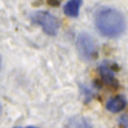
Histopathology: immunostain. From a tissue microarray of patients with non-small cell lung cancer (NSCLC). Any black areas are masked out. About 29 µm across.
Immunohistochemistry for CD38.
Tissue type: alveolar tissue.